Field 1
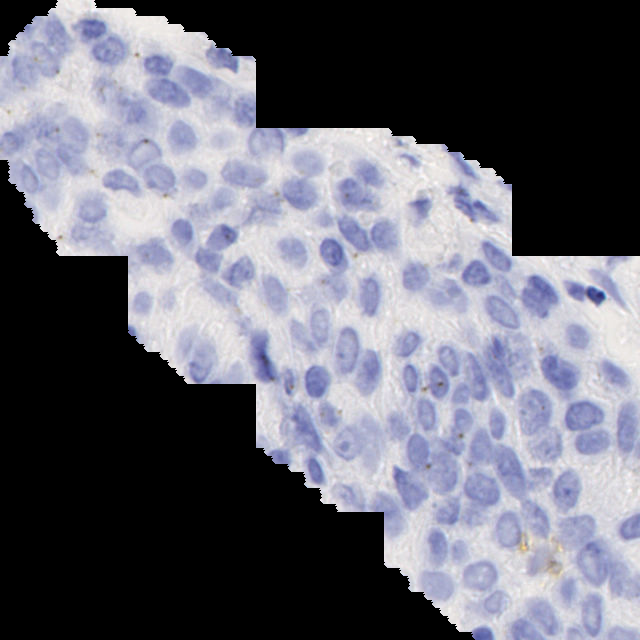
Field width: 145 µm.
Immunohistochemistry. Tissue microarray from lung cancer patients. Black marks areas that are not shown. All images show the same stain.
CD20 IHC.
{"tissue": "tumor"}
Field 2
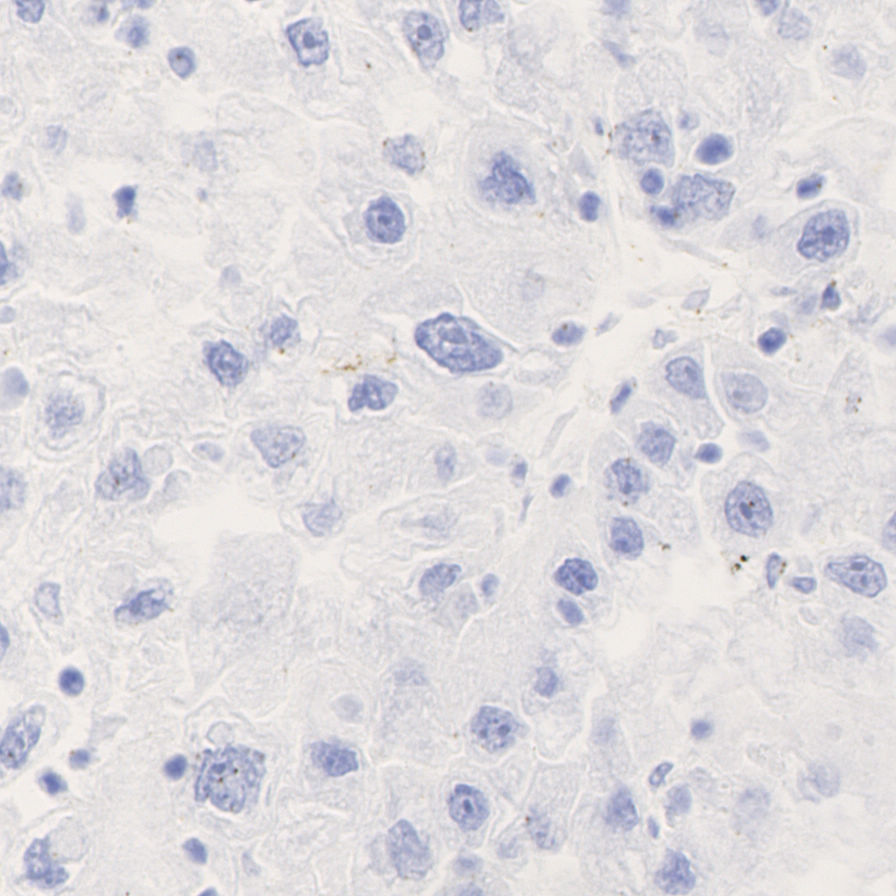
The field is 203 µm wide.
{"tissue": "tumor"}
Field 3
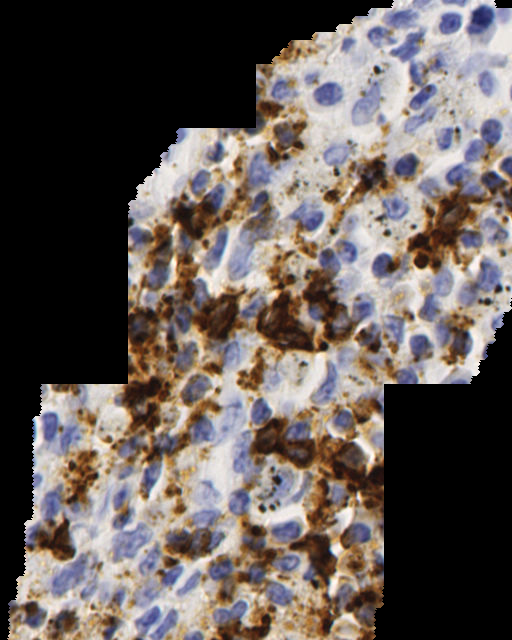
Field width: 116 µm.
{"tissue": "immune cells"}
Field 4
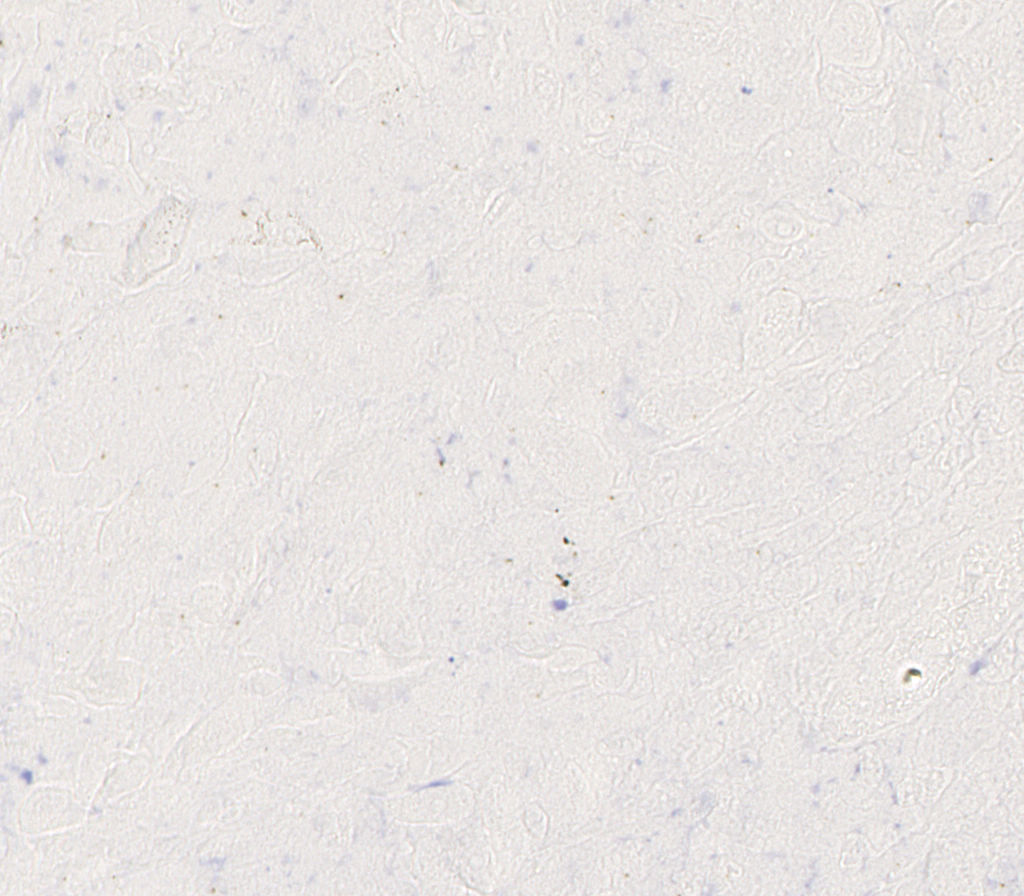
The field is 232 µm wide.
{"tissue": "necrosis"}
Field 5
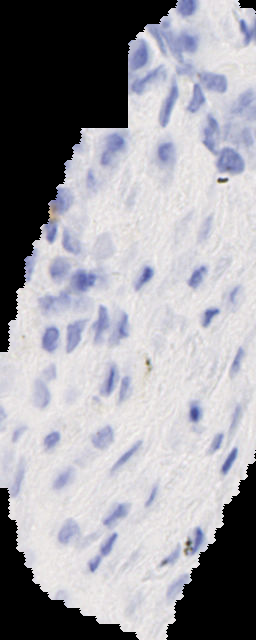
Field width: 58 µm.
{"tissue": "stroma"}